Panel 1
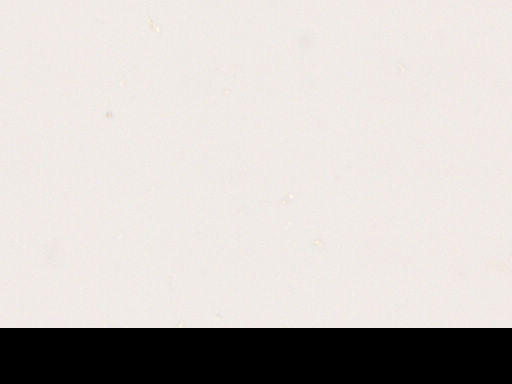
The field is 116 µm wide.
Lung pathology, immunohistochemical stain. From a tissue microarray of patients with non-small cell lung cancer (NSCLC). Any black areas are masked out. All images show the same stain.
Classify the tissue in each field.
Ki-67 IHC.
Background.
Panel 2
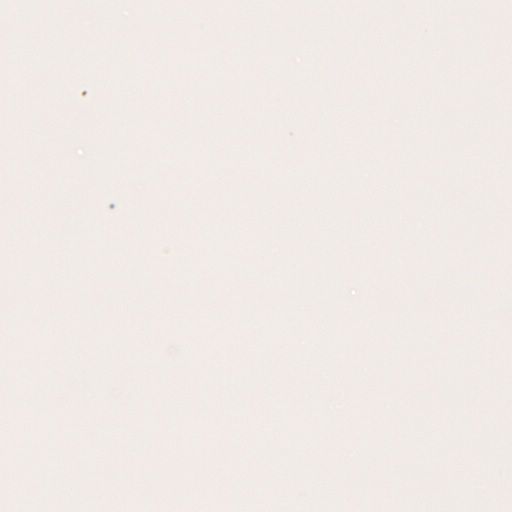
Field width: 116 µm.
Background.
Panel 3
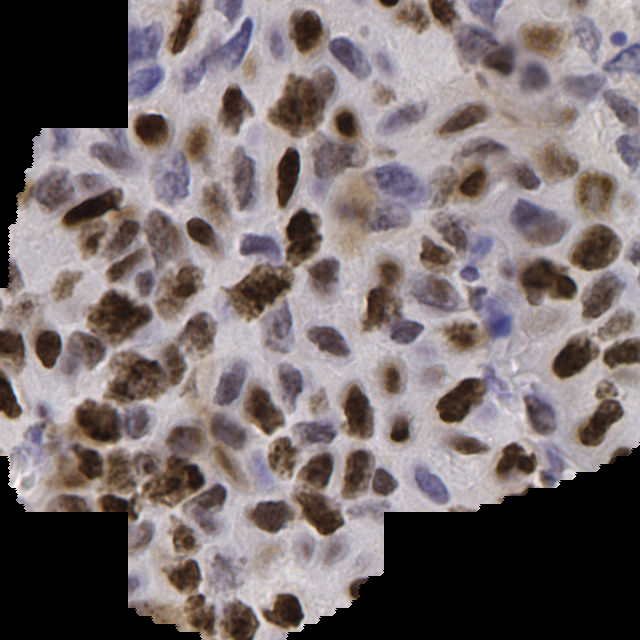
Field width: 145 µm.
Tumor tissue.
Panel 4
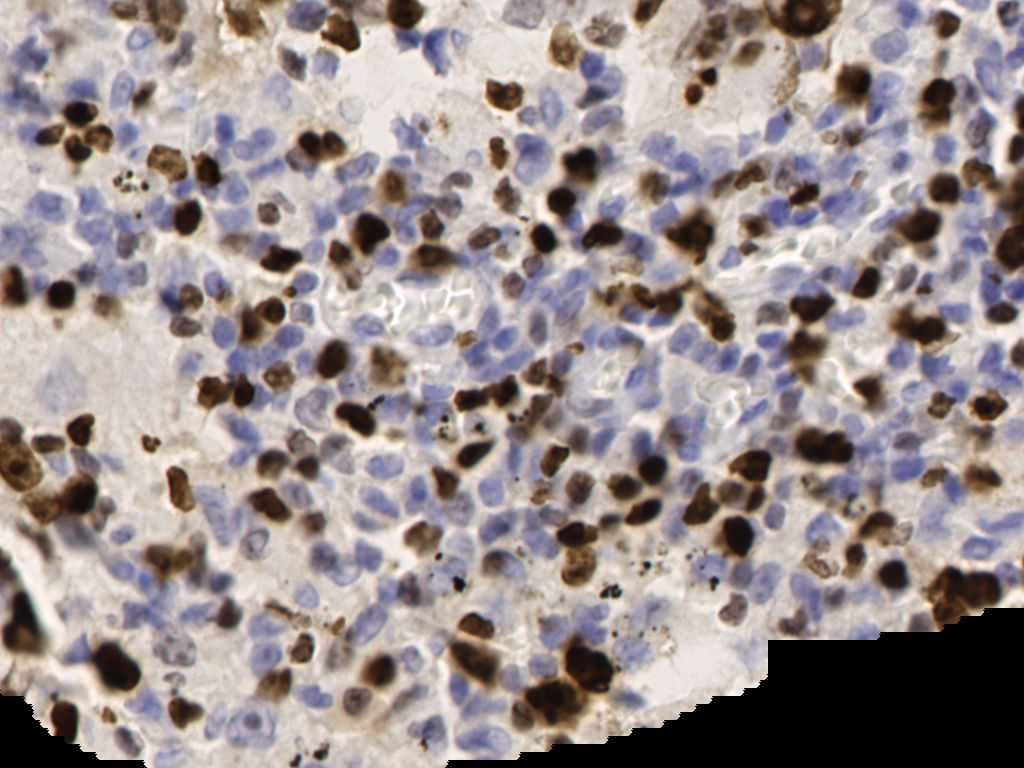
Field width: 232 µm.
Tumor tissue.